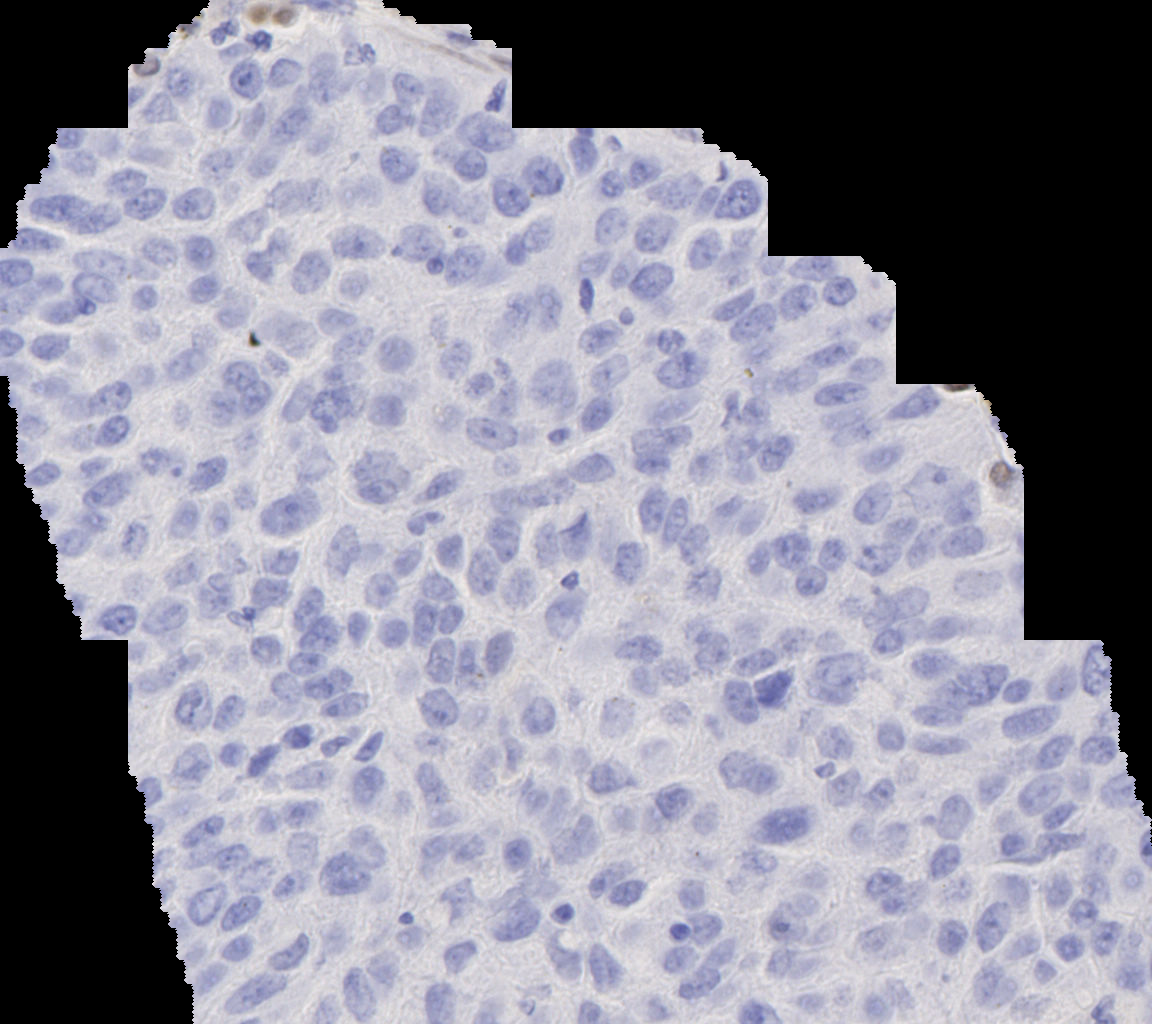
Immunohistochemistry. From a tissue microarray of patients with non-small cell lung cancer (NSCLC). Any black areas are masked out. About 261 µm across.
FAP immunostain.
Predominantly tumor.